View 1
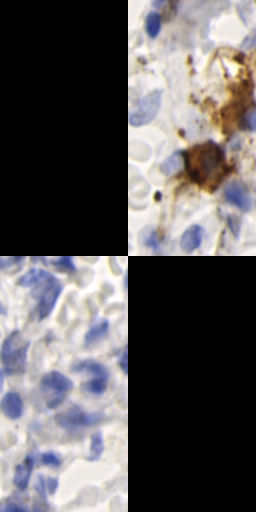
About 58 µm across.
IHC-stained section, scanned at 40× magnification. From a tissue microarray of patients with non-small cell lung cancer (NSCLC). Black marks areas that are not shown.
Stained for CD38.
The field consists mainly of alveoli.
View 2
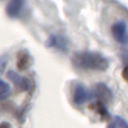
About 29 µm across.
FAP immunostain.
Alveoli.